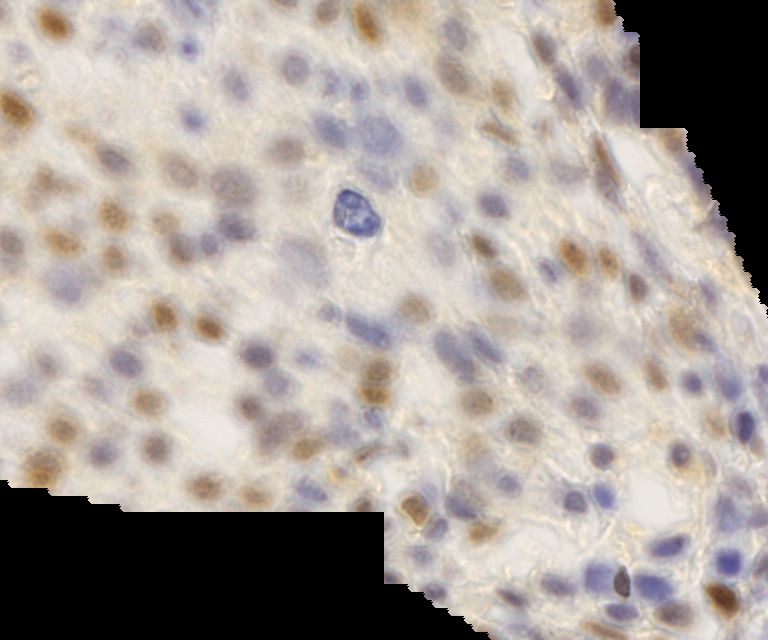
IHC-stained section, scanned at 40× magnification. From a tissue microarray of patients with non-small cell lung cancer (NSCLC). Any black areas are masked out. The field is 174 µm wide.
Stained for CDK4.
{"tissue": "tumor"}